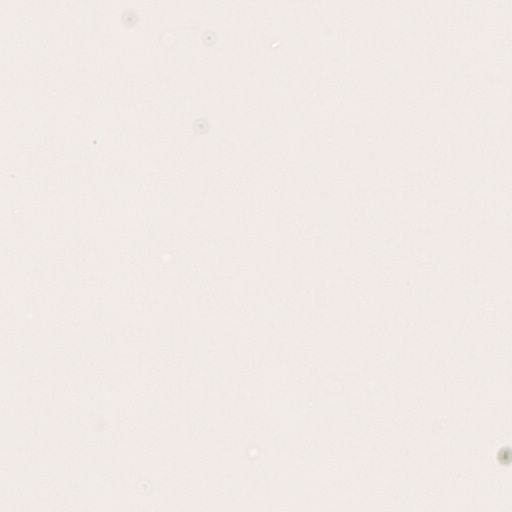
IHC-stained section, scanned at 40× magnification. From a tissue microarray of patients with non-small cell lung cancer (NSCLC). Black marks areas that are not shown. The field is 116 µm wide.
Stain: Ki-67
Tissue: background